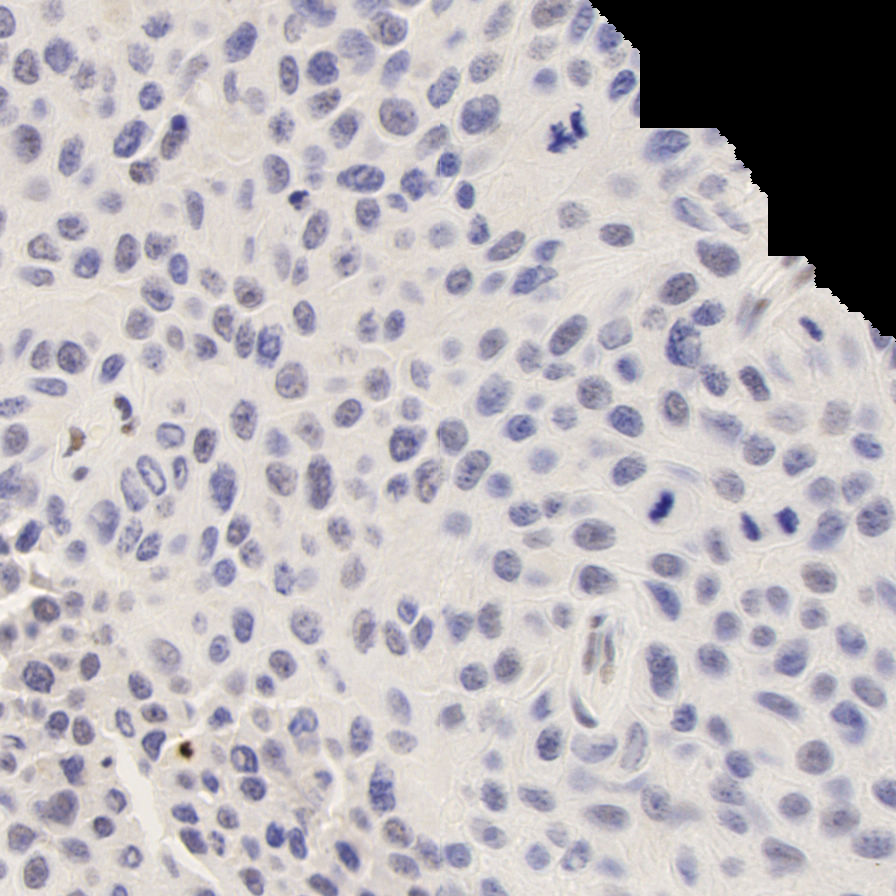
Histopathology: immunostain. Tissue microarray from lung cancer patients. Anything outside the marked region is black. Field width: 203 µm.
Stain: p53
Tissue: tumor